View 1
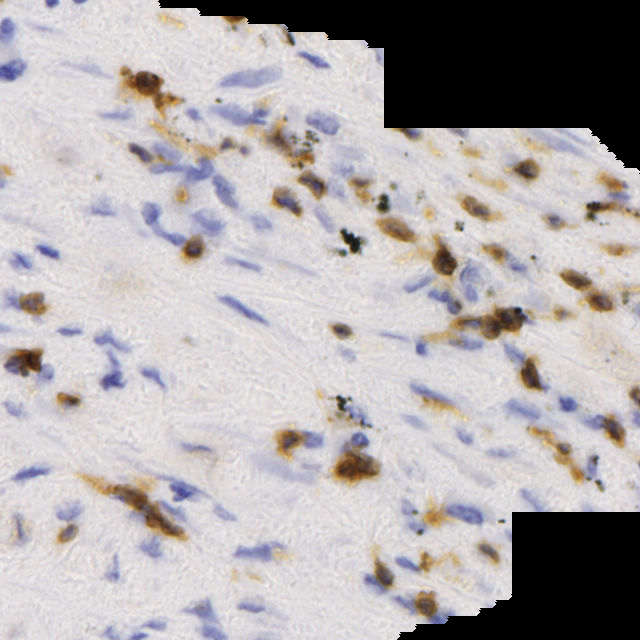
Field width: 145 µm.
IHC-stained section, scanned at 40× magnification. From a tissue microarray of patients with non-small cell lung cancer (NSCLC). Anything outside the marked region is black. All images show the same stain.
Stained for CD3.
The region was marked as stroma.
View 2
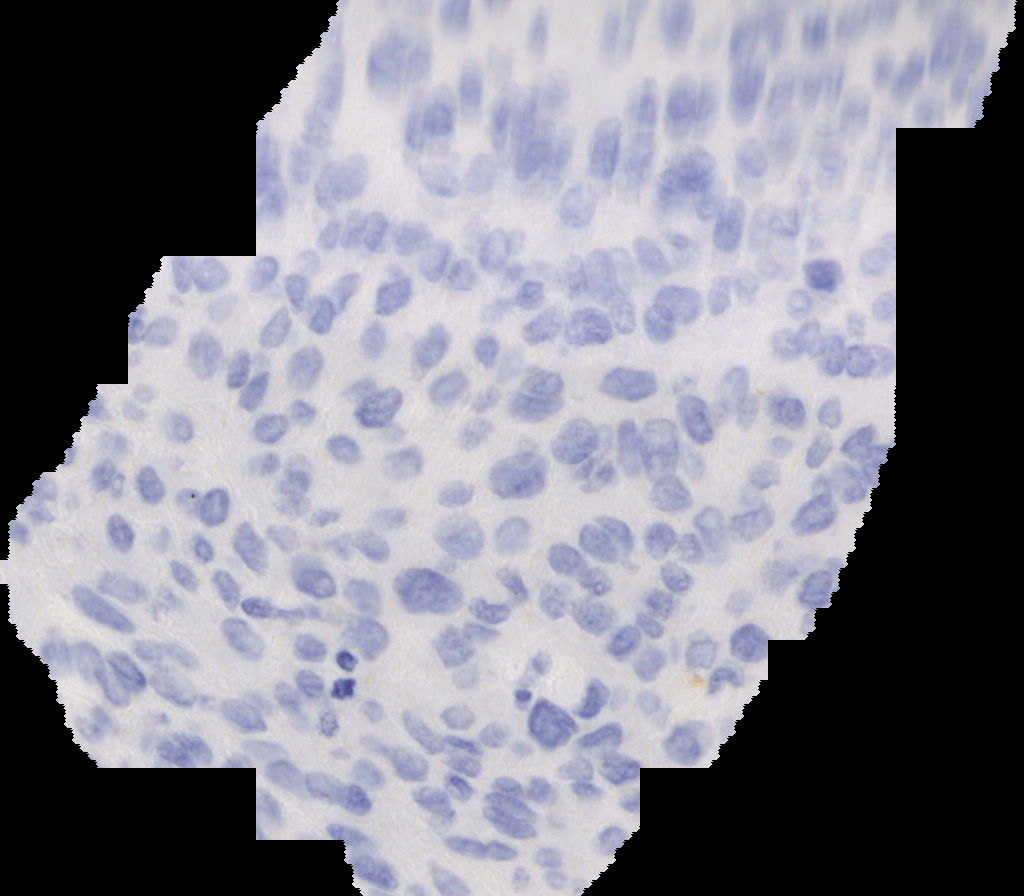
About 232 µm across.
Tissue type: tumor tissue.